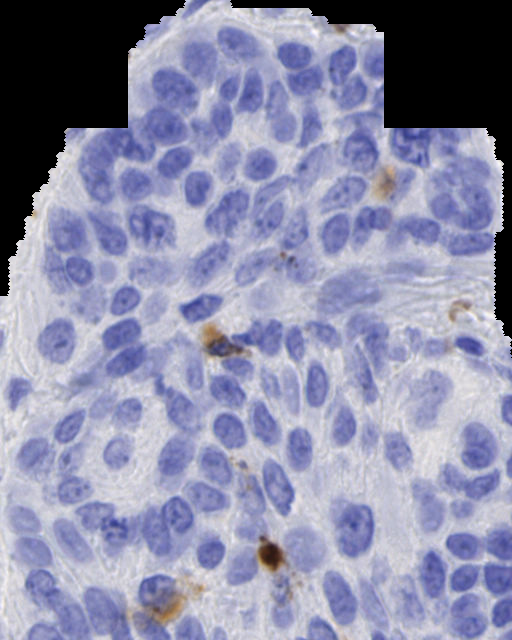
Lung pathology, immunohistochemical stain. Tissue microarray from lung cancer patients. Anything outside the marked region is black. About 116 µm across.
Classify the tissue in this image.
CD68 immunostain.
Tumor cells.